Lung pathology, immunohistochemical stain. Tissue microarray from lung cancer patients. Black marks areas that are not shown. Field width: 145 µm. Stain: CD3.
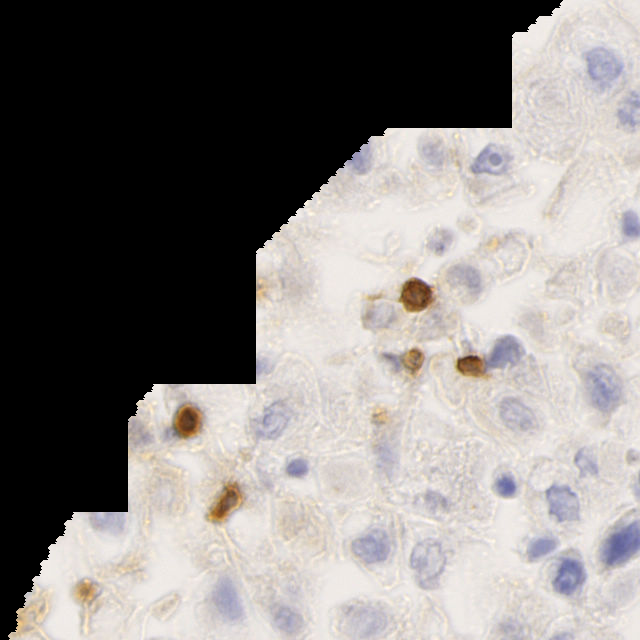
{"tissue": "tumor"}